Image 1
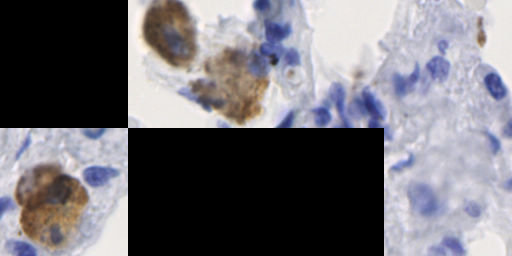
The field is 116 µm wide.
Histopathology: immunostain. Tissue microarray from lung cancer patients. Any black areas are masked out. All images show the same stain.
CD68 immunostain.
Alveoli.
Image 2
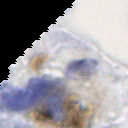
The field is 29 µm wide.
Predominantly alveoli.
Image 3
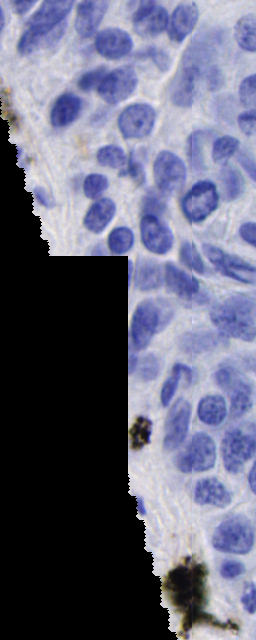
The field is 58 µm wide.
The region was marked as tumor tissue.